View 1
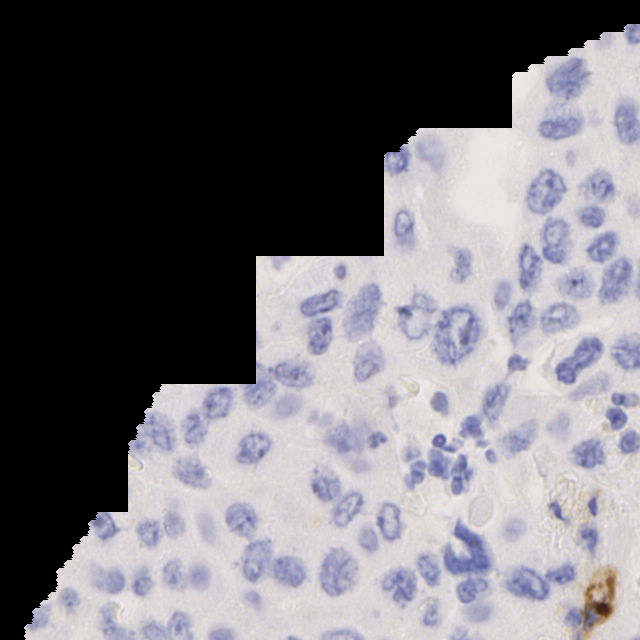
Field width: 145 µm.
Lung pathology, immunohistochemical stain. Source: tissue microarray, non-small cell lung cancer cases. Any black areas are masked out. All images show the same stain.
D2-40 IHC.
The field consists mainly of tumor cells.
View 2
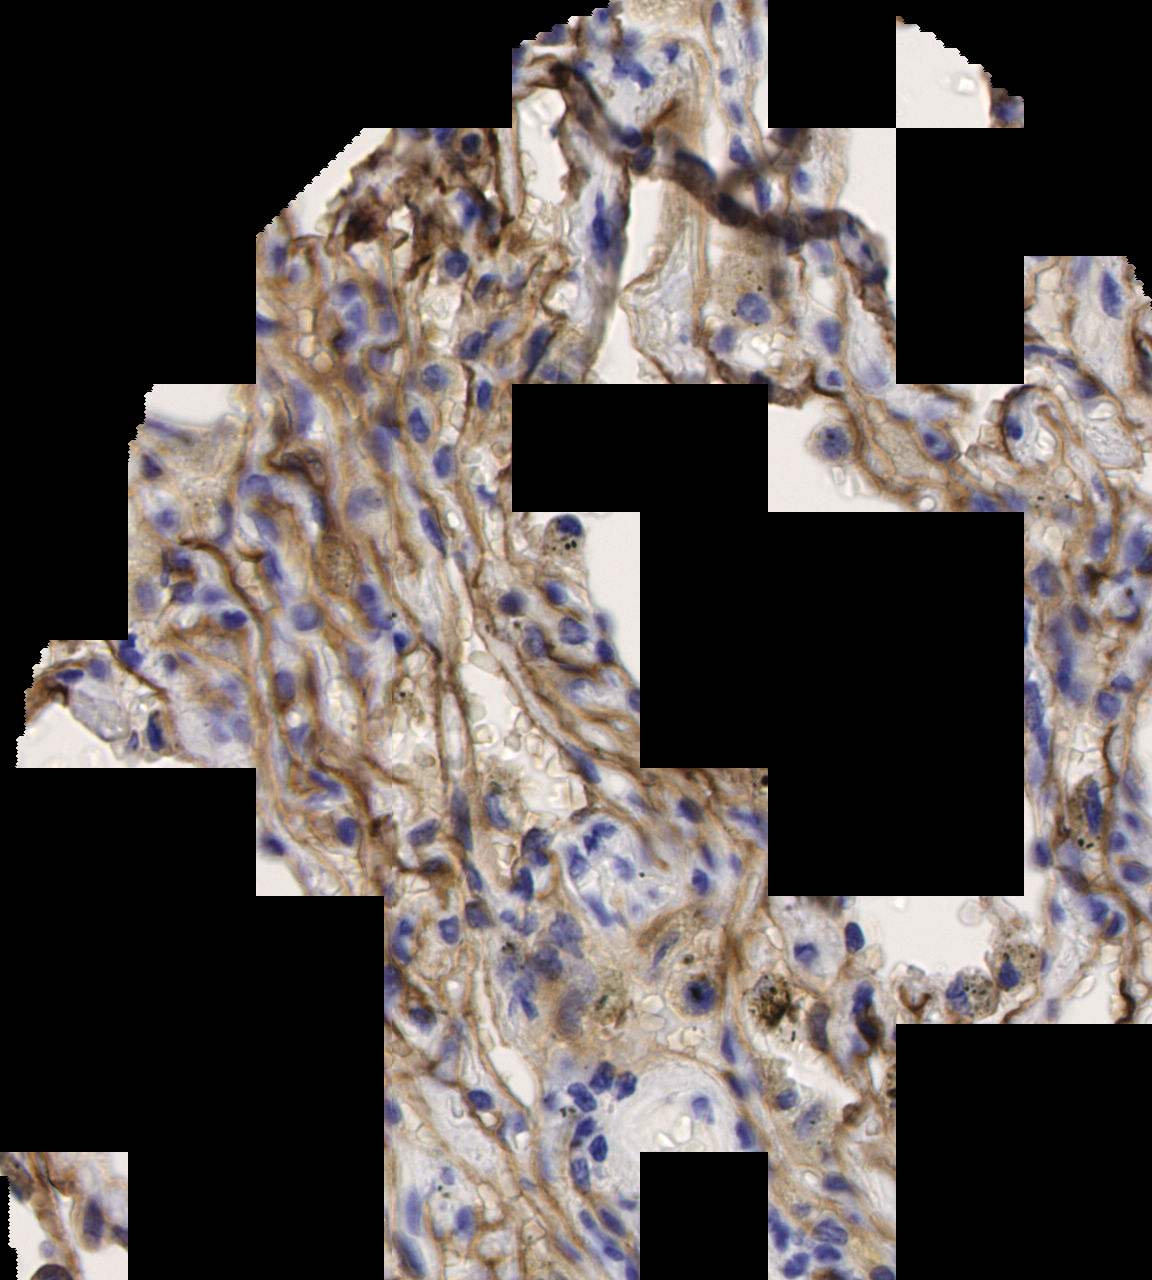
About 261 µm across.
This field shows alveolar tissue.